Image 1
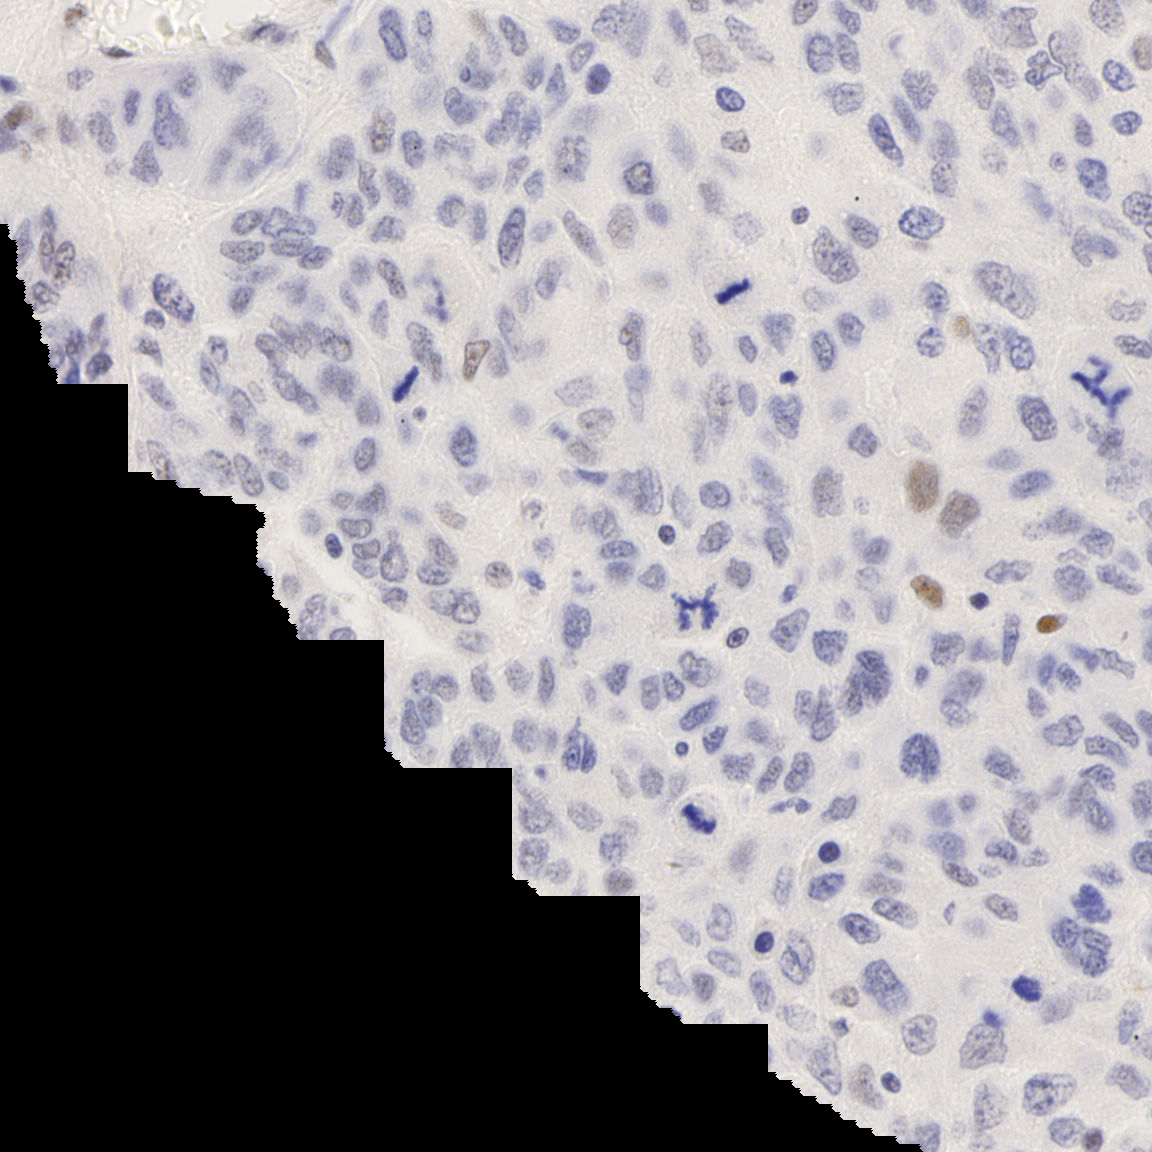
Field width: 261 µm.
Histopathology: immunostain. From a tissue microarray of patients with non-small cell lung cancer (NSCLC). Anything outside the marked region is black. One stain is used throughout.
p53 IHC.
{"tissue": "tumor"}
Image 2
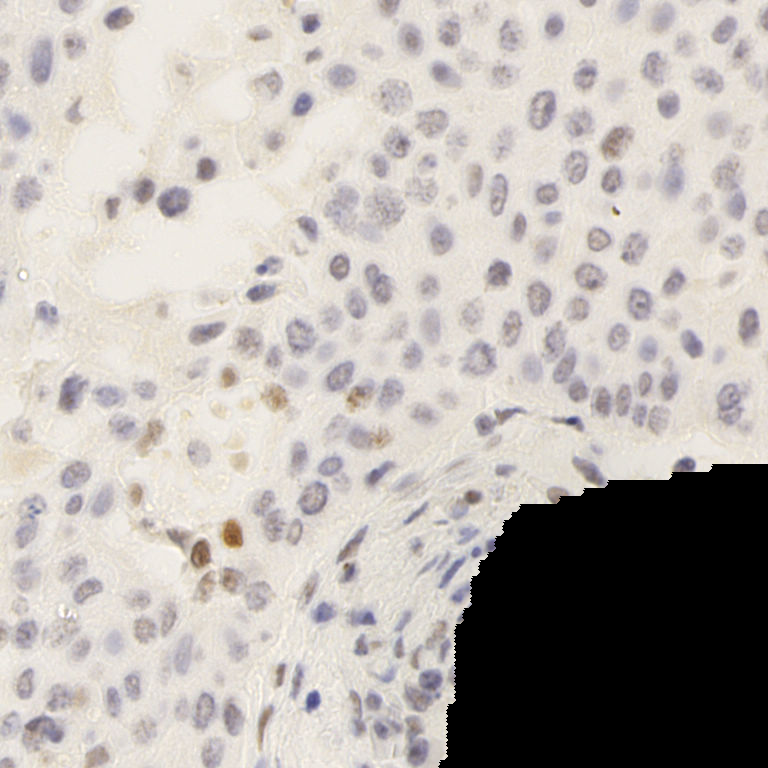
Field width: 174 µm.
{"tissue": "tumor"}
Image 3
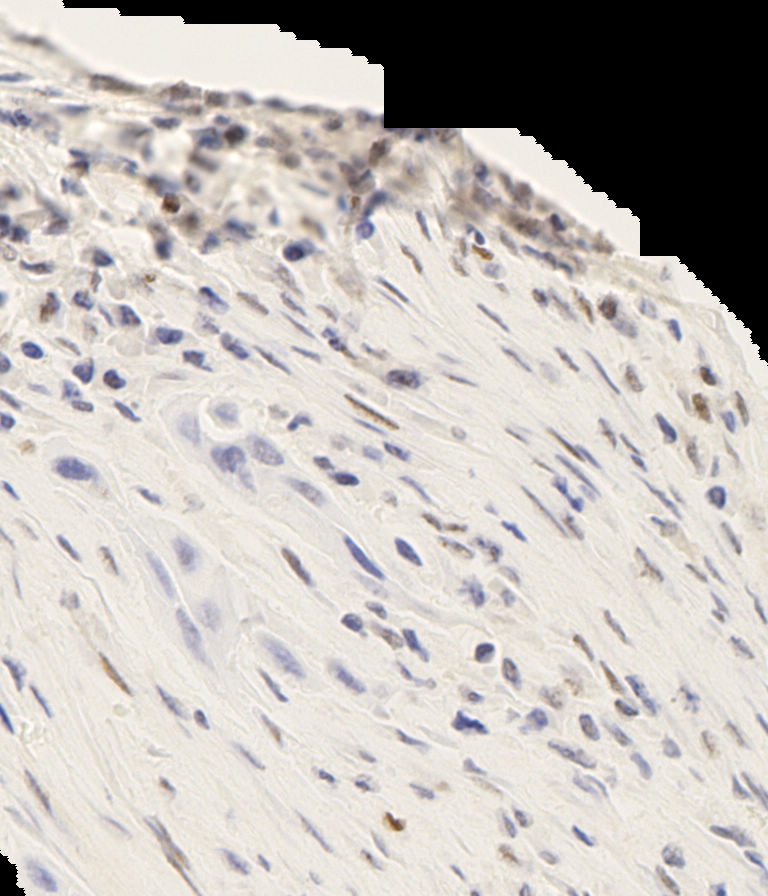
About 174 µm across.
{"tissue": "stroma"}